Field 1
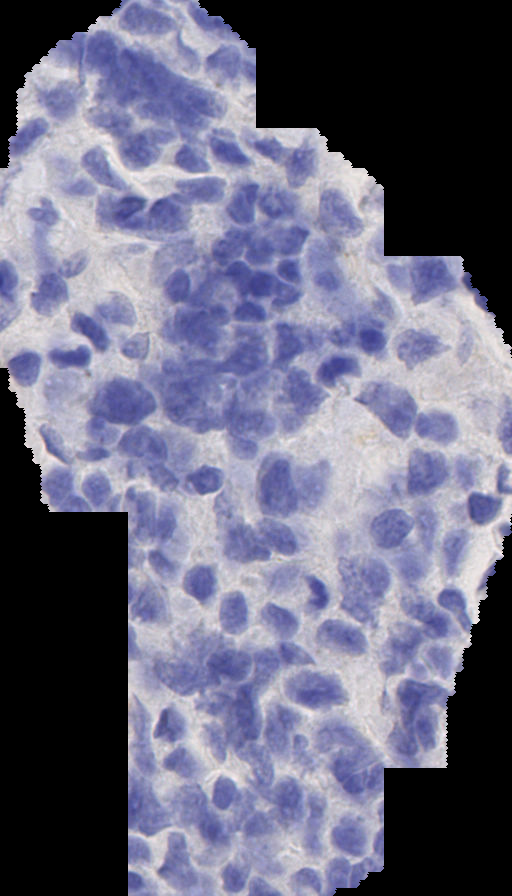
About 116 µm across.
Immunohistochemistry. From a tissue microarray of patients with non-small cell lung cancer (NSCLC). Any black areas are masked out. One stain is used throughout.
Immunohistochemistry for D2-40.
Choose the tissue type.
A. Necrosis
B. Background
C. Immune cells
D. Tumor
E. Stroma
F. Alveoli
D. Tumor
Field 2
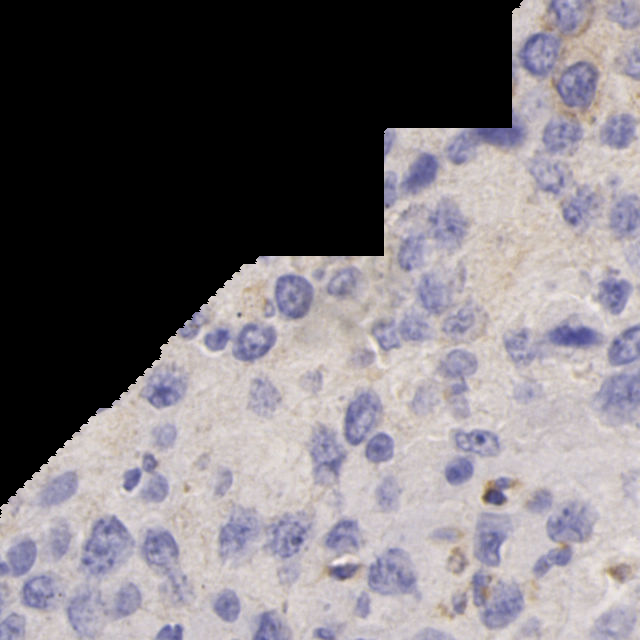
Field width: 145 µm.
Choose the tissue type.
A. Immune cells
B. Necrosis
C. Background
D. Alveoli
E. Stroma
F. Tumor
F. Tumor